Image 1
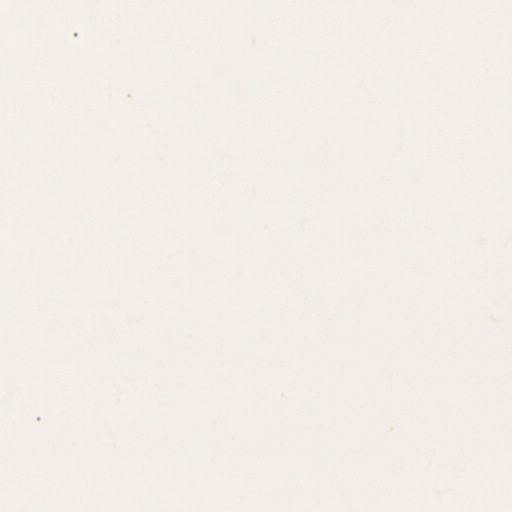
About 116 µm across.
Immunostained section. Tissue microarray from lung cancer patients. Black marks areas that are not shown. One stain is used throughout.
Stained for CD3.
Tissue type: background.
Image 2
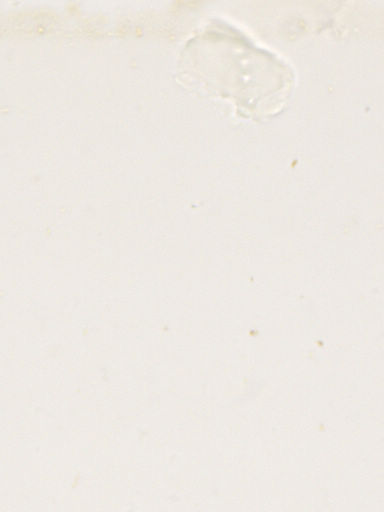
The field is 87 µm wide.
Labeled "background".